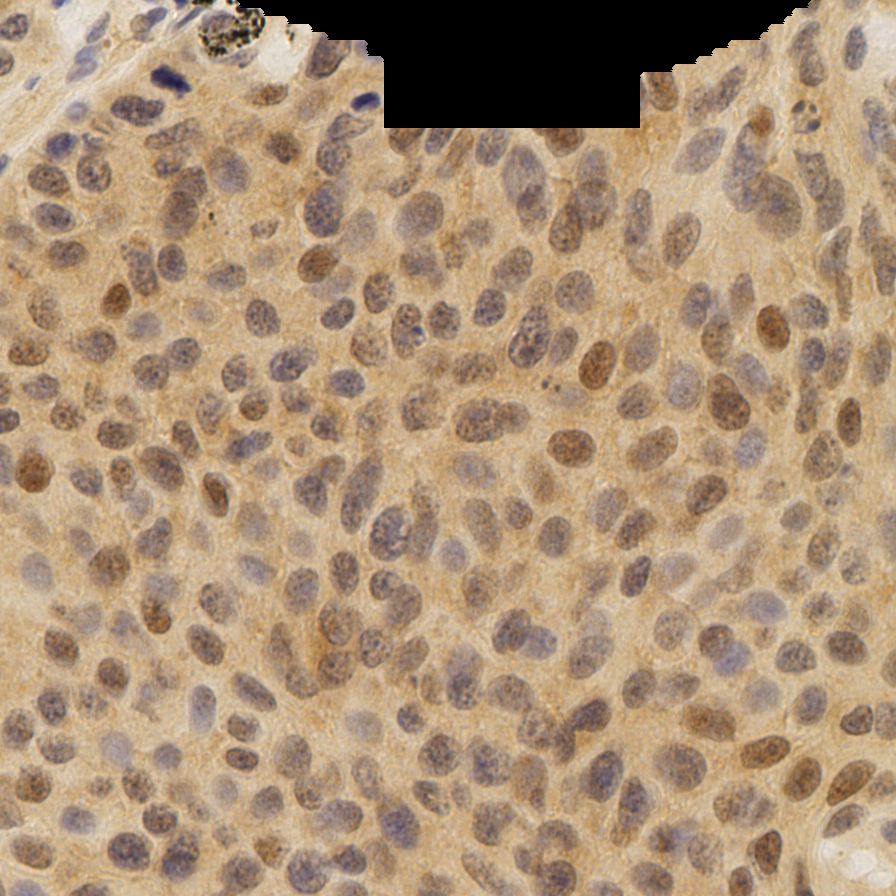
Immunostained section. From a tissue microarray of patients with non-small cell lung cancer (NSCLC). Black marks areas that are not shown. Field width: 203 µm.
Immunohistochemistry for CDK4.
The region was marked as tumor.